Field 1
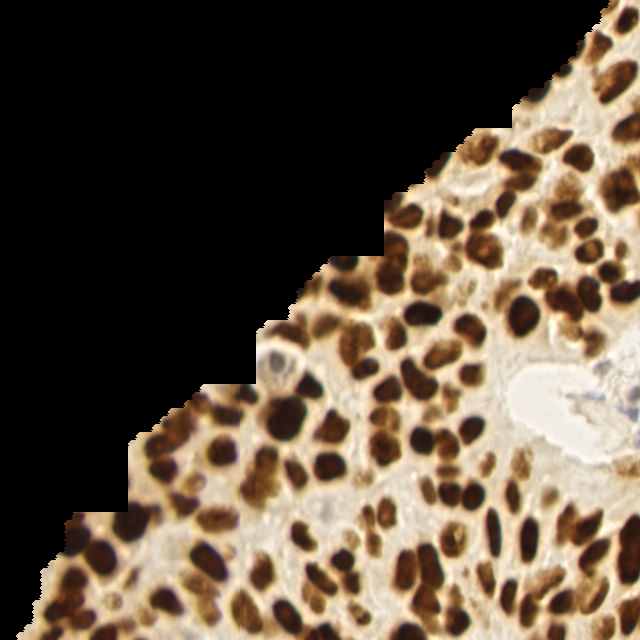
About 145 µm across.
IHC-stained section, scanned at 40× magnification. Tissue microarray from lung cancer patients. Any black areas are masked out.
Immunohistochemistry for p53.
The field consists mainly of tumor cells.
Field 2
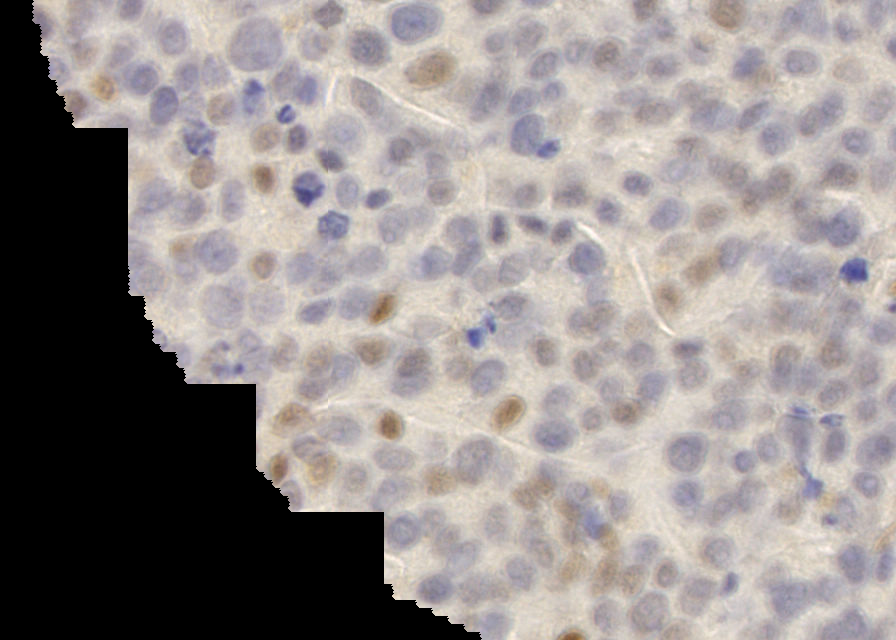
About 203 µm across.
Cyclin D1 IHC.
The field consists mainly of tumor cells.
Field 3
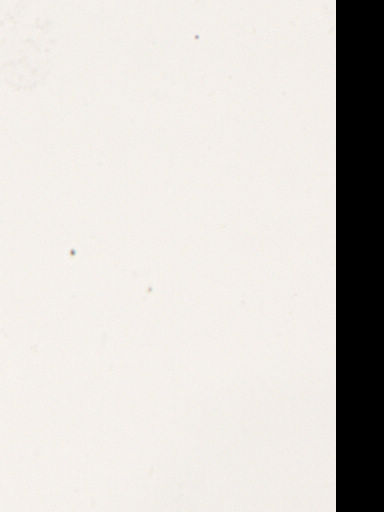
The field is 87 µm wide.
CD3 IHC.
Tissue type: background.